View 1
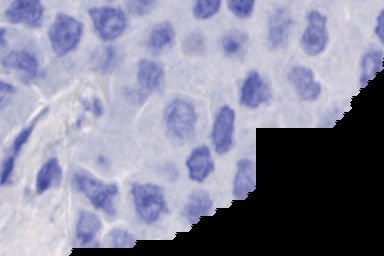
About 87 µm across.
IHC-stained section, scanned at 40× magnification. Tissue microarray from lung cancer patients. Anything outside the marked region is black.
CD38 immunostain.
The field consists mainly of tumor.
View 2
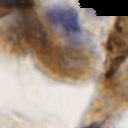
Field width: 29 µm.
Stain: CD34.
The field consists mainly of alveolar tissue.
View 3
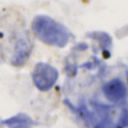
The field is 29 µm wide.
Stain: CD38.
Tissue type: alveolar tissue.
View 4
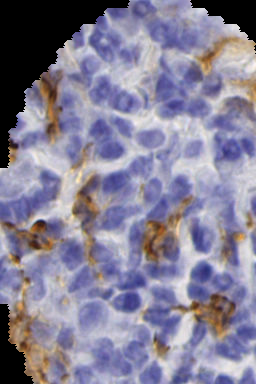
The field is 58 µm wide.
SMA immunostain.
Predominantly immune cells.